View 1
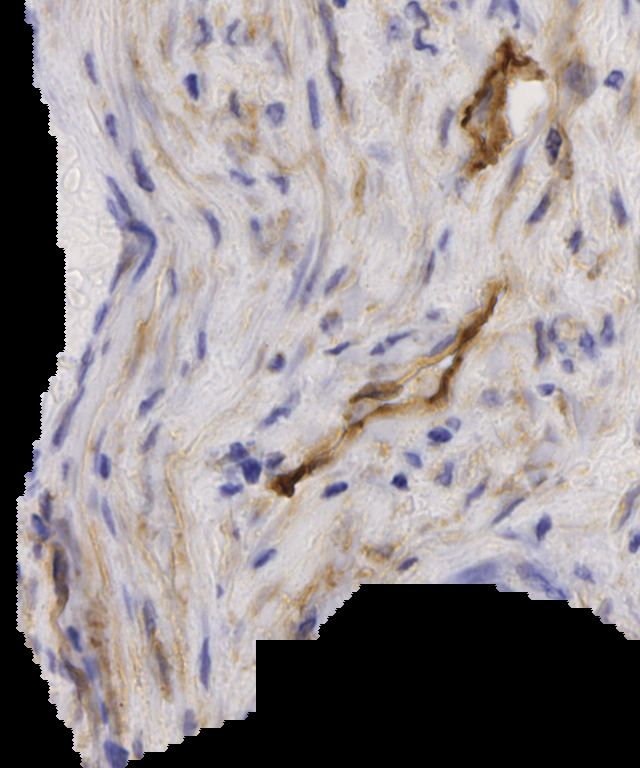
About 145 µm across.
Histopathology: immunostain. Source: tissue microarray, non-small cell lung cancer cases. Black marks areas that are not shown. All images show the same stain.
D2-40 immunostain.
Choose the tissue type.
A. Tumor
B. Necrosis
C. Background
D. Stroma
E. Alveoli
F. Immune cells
D. Stroma
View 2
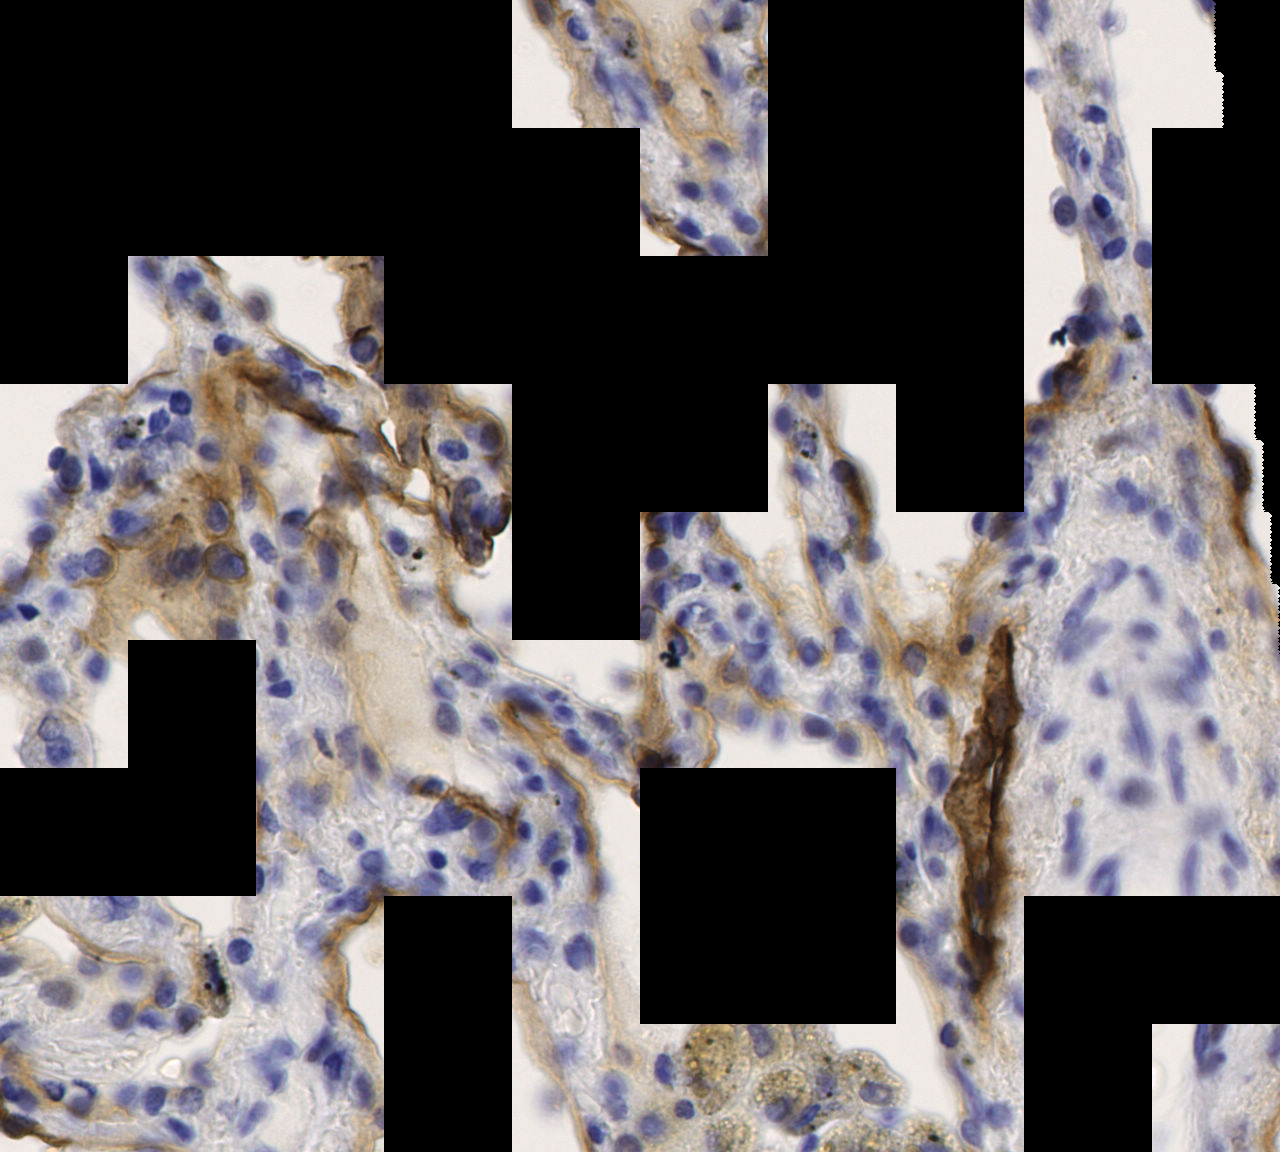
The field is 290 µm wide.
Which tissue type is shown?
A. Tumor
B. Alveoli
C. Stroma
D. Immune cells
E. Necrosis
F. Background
B. Alveoli